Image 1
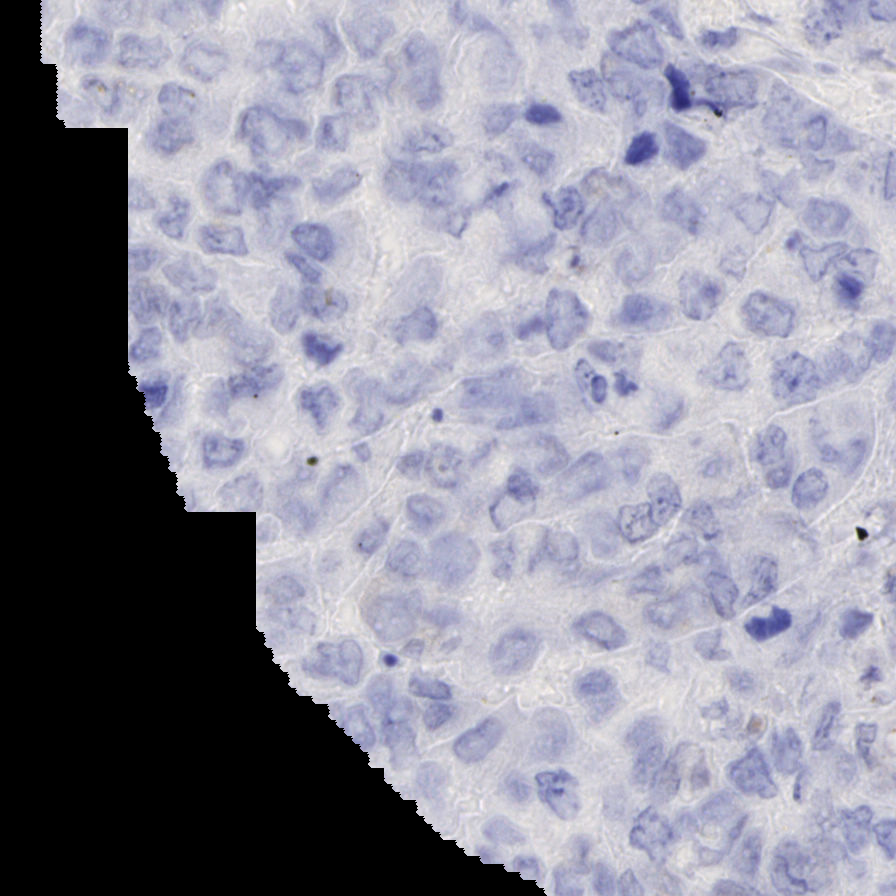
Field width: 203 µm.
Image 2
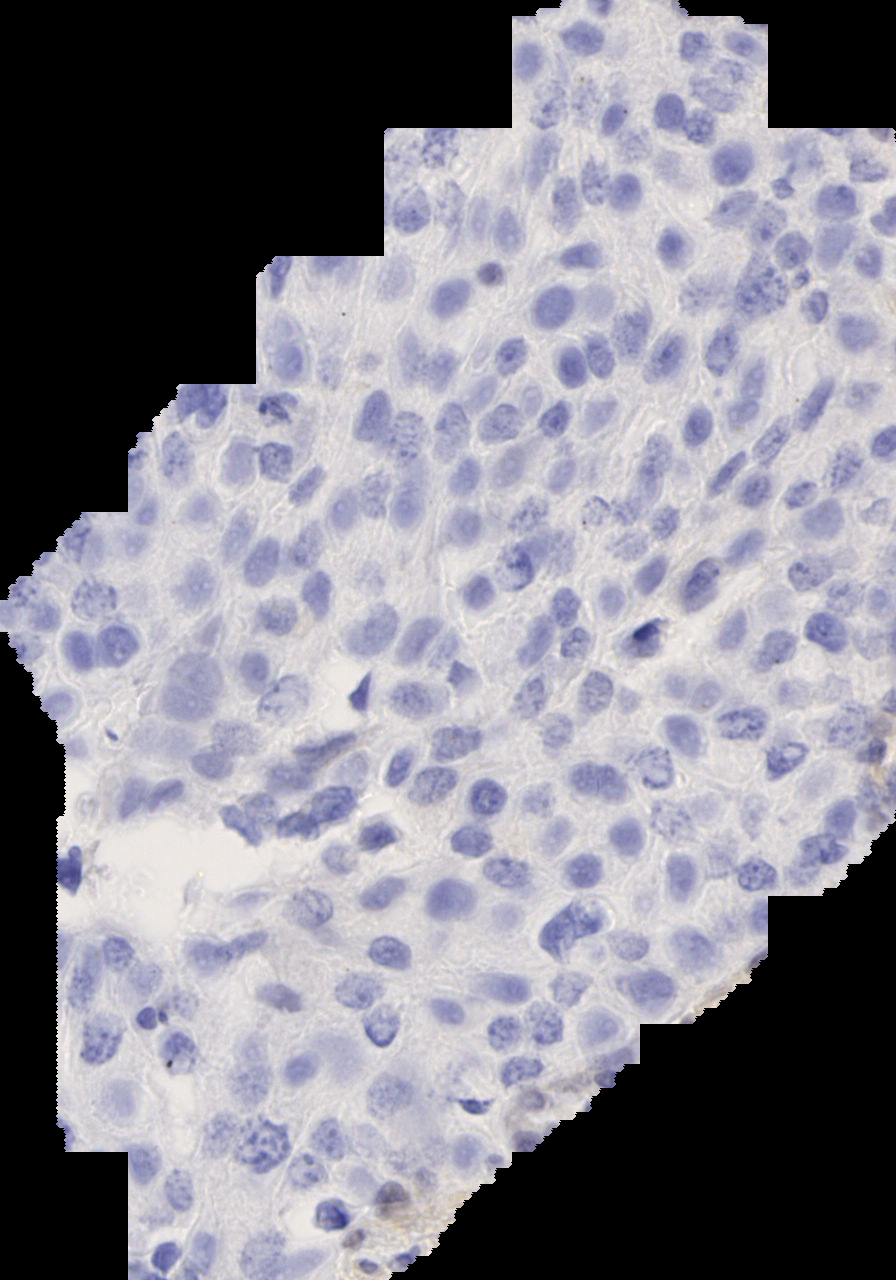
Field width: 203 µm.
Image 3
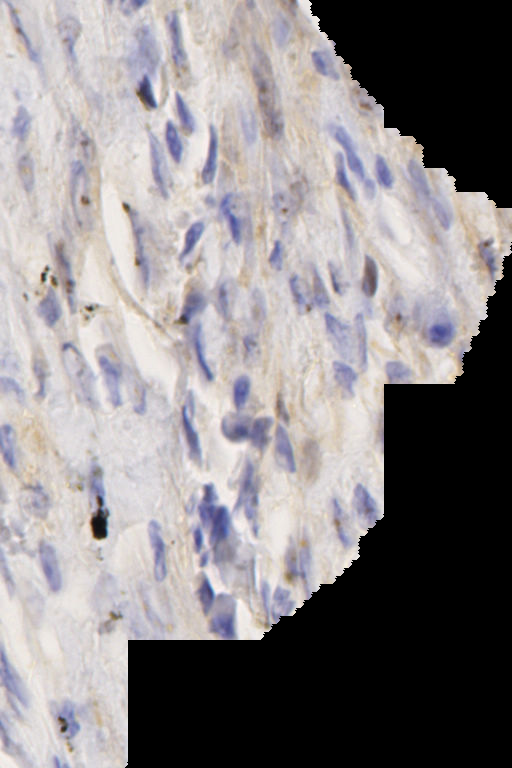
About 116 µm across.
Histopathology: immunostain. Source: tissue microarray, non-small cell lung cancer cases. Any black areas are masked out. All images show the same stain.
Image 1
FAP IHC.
This field shows tumor cells.
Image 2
Tumor cells.
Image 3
The field consists mainly of stroma.